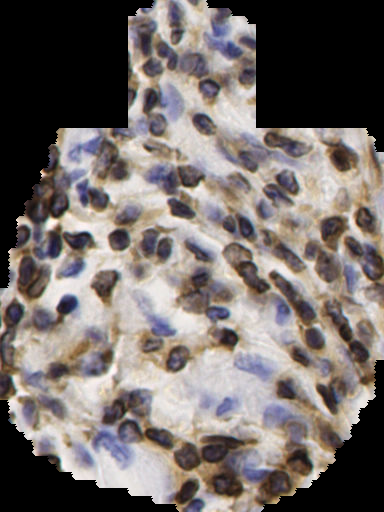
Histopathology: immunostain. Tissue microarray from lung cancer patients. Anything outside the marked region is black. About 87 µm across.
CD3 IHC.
Immune cells.